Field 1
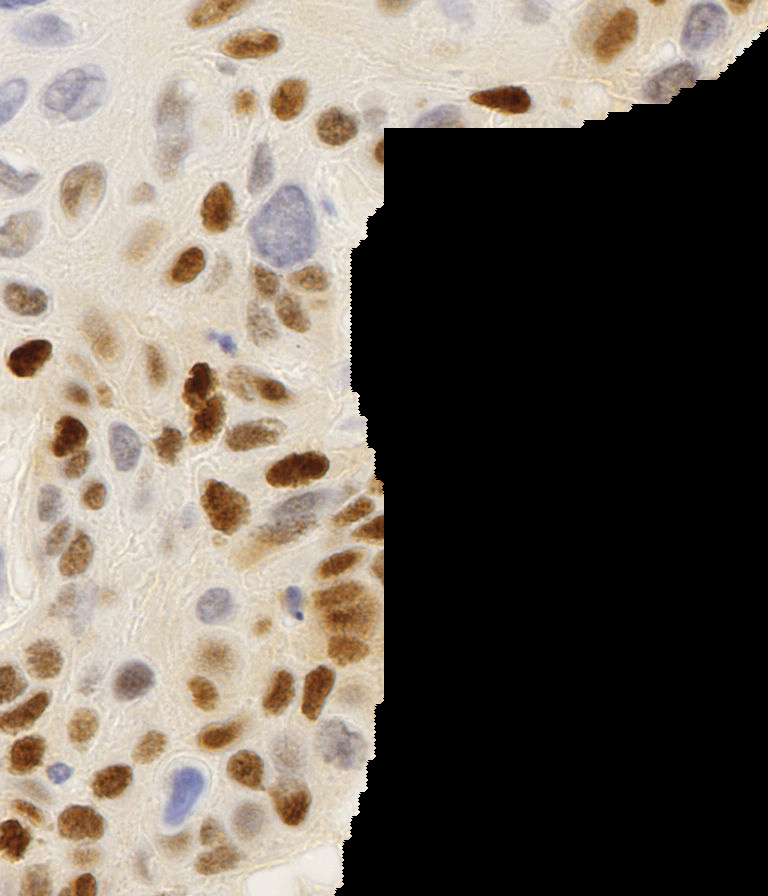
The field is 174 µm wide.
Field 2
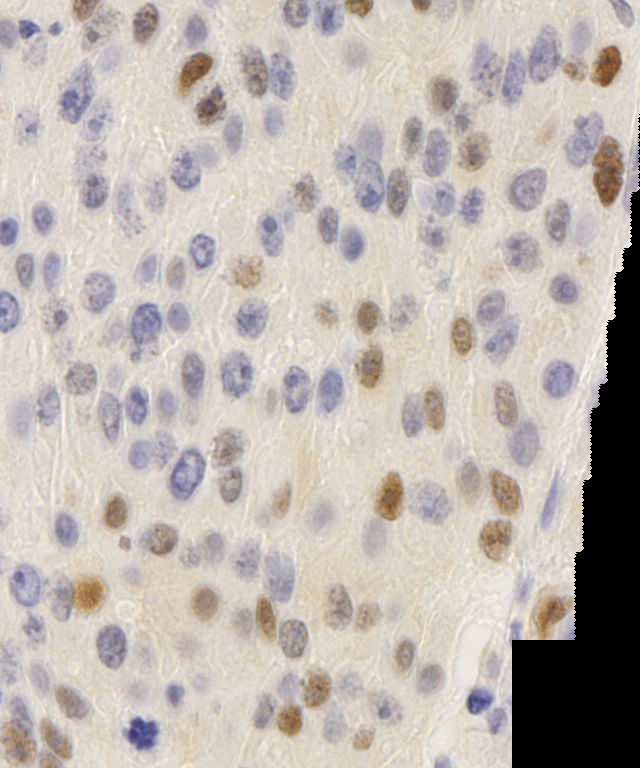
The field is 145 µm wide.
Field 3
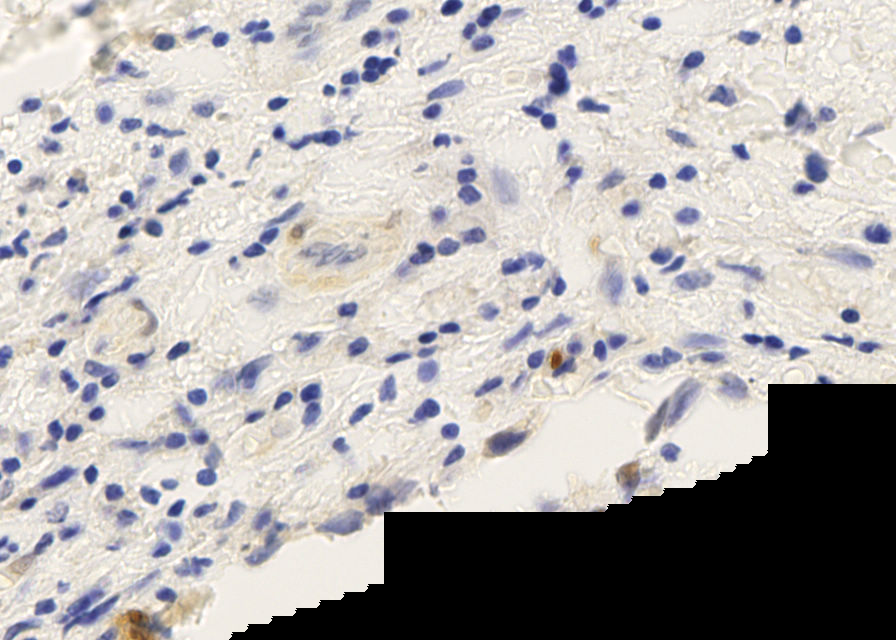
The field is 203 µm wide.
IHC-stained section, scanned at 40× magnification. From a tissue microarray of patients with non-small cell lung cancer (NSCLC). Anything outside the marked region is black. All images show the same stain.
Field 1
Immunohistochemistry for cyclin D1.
{"tissue": "tumor"}
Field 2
{"tissue": "tumor"}
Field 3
{"tissue": "stroma"}